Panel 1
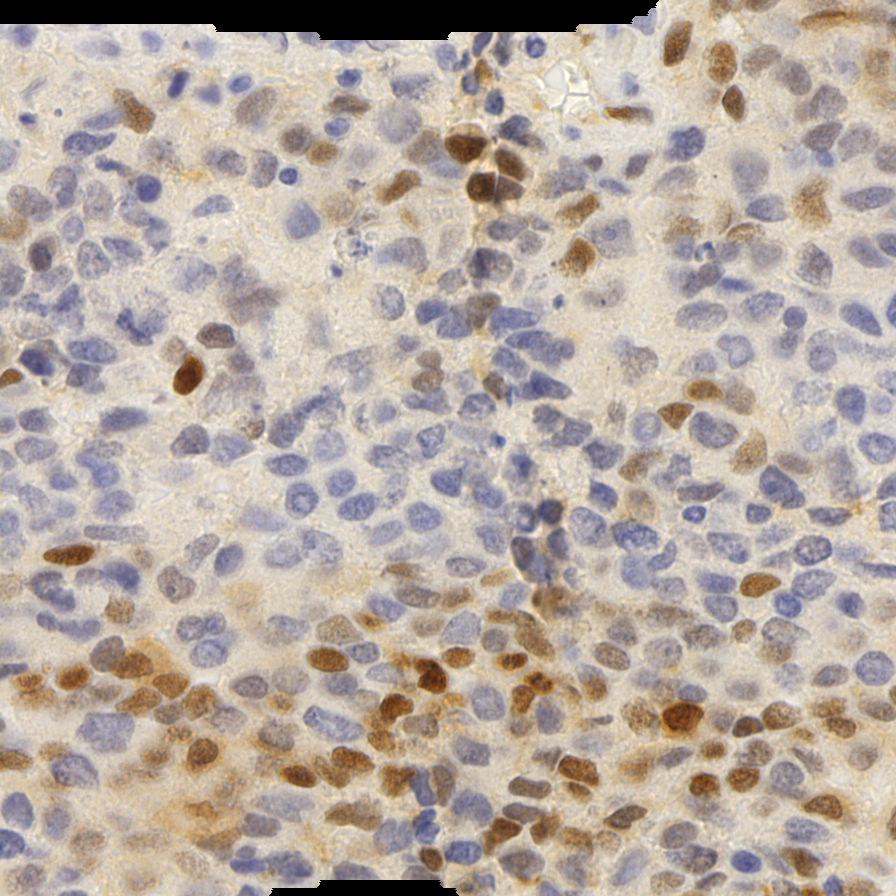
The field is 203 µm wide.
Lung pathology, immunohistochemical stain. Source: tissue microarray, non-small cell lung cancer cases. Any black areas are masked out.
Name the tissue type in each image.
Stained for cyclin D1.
Tumor.
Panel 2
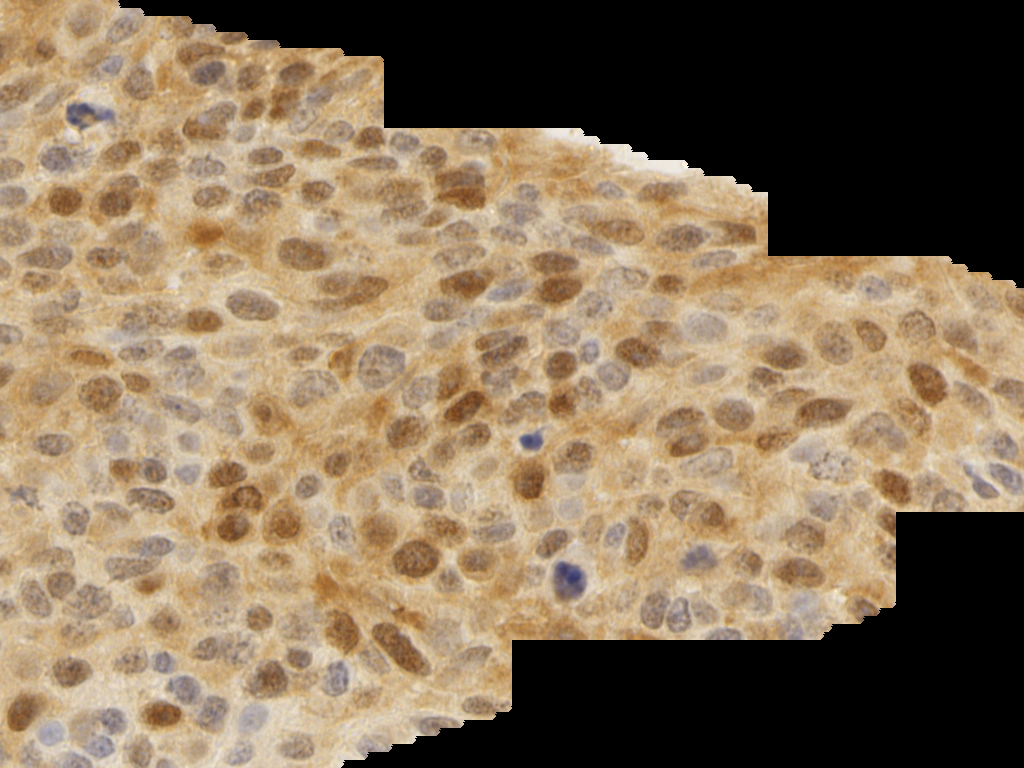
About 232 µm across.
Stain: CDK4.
Tumor.